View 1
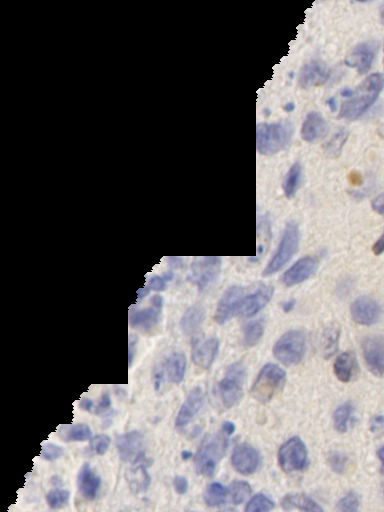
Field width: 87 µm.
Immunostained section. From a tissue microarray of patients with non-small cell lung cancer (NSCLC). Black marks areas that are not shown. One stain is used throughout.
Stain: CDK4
Tissue: tumor
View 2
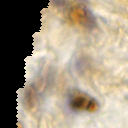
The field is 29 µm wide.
Tissue: alveoli
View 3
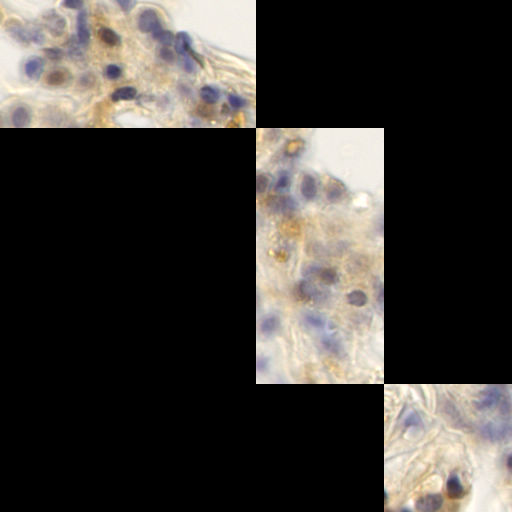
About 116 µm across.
Tissue: alveoli